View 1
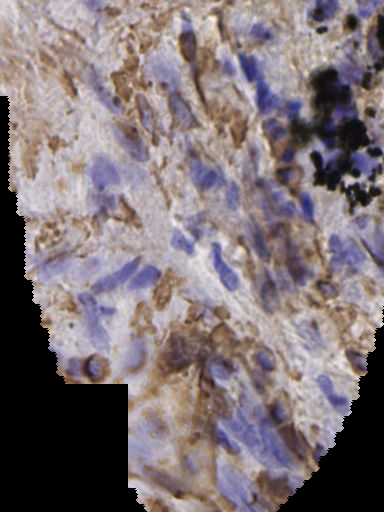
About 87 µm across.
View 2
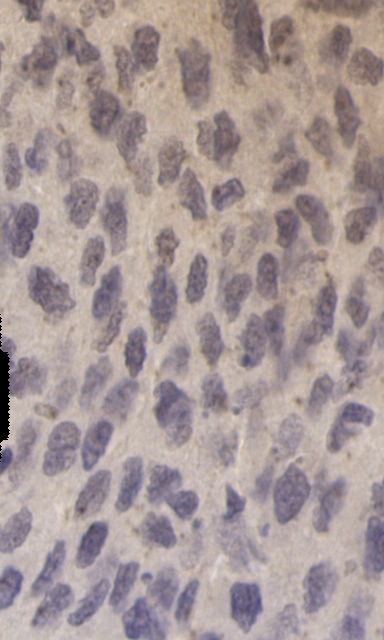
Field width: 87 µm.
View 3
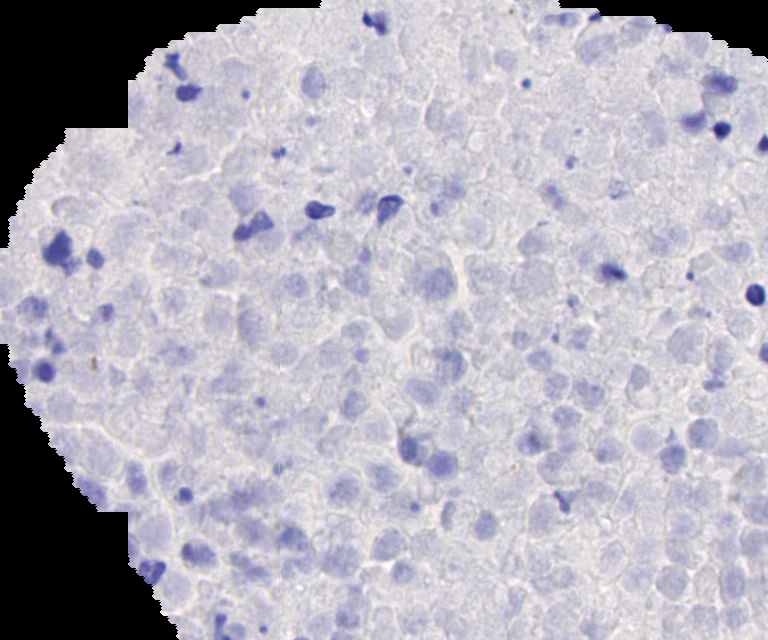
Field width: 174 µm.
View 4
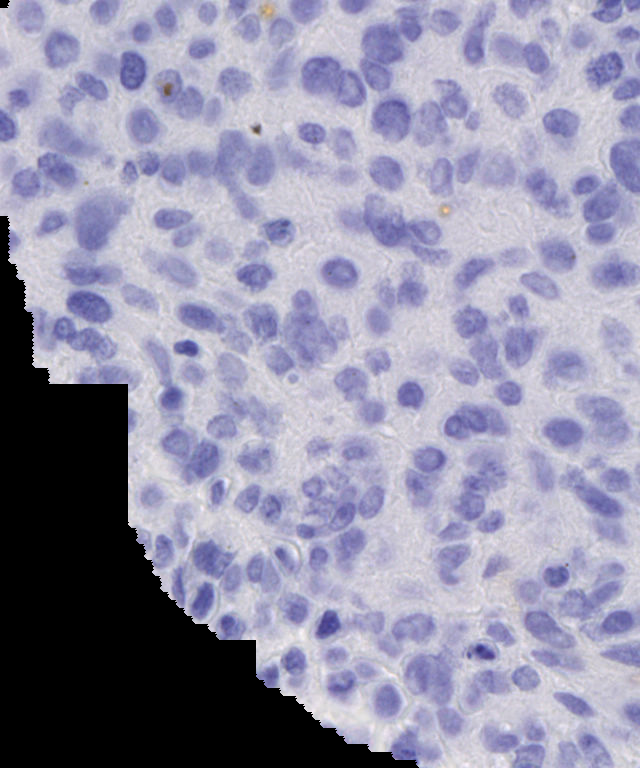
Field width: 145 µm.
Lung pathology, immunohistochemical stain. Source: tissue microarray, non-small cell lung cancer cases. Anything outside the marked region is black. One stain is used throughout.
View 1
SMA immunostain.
{"tissue": "stroma"}
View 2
{"tissue": "tumor"}
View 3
{"tissue": "necrosis"}
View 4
{"tissue": "tumor"}